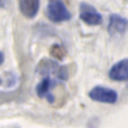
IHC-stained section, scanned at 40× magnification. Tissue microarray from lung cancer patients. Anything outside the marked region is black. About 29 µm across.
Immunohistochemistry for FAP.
Alveolar tissue.